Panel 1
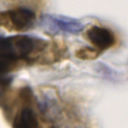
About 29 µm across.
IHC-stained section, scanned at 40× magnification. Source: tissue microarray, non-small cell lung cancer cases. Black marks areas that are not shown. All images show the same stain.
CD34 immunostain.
Alveolar tissue.
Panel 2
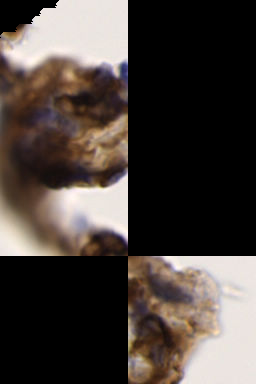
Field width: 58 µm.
This field shows alveolar tissue.